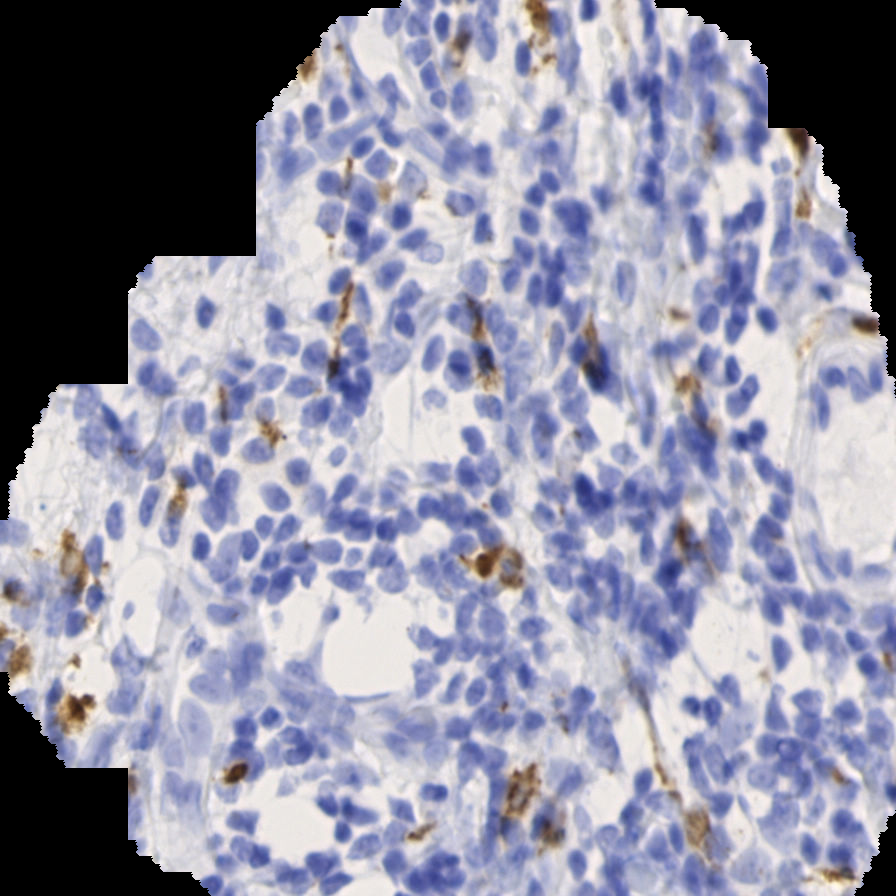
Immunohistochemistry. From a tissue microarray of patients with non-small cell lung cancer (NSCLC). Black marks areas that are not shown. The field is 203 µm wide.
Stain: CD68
Tissue: immune cells